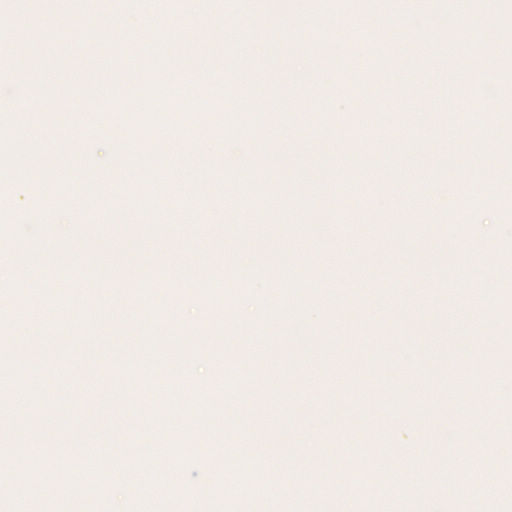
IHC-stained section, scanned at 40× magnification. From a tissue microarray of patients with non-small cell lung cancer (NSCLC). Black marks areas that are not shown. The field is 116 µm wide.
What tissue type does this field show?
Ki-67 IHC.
Background.